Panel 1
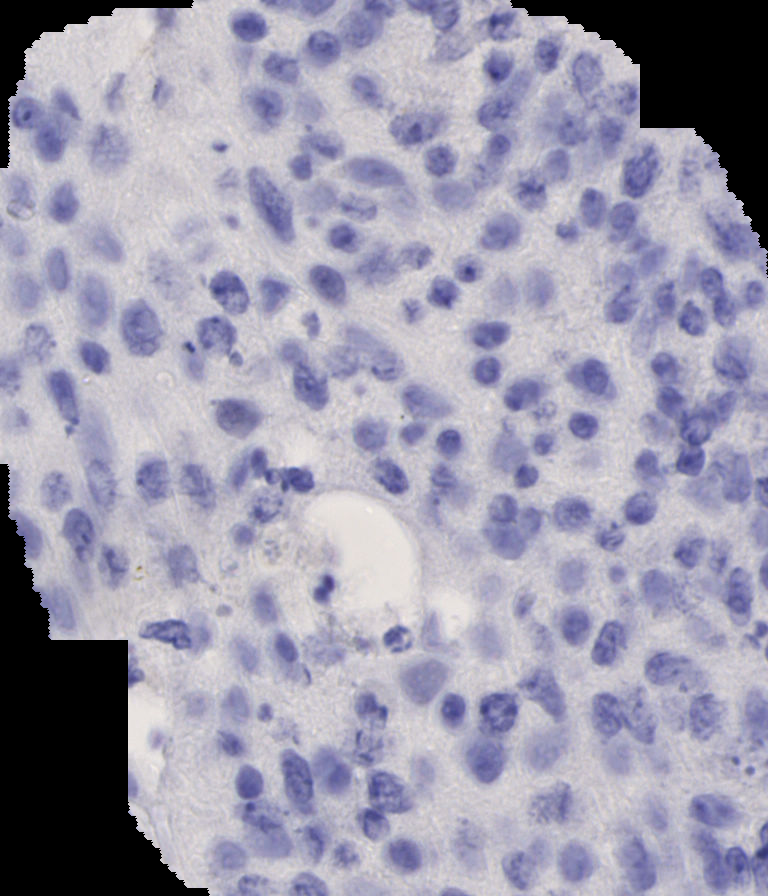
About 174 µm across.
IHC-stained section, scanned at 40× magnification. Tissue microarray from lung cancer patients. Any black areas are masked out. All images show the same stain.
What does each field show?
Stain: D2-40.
Tumor cells.
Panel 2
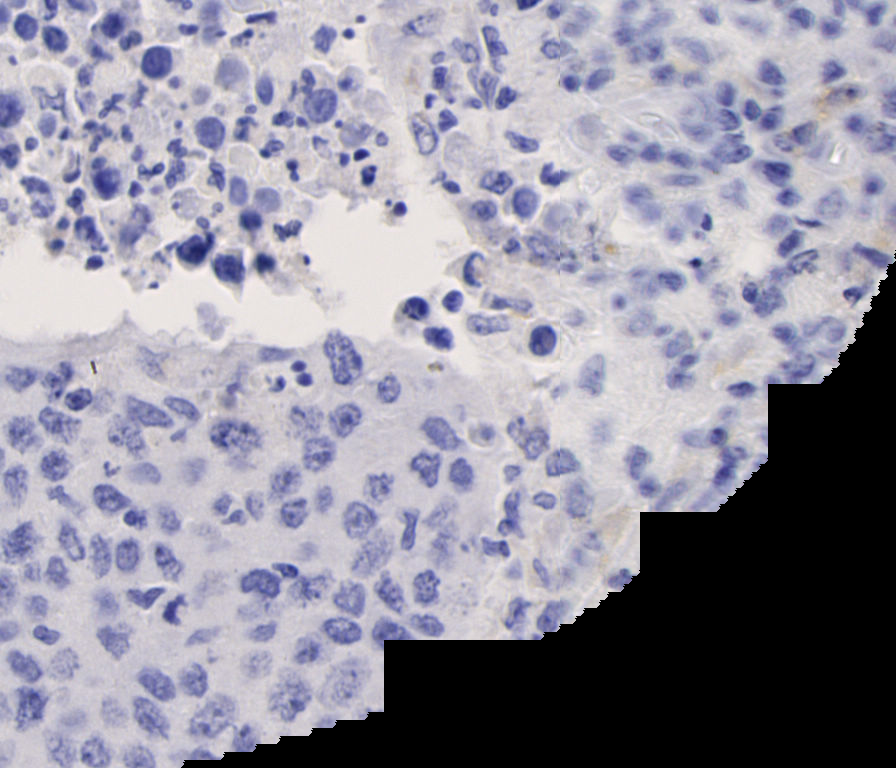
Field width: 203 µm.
Tumor cells.